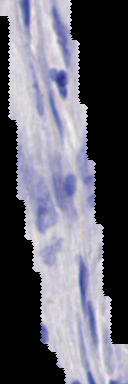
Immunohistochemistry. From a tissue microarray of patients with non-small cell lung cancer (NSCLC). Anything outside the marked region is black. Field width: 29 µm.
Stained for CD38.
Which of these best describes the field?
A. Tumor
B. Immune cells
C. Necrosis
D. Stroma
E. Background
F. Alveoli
D. Stroma